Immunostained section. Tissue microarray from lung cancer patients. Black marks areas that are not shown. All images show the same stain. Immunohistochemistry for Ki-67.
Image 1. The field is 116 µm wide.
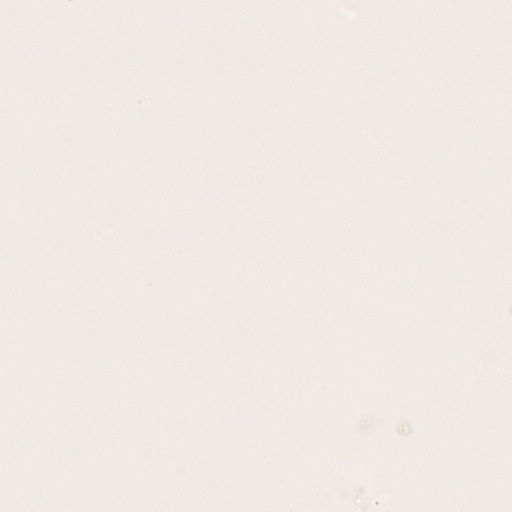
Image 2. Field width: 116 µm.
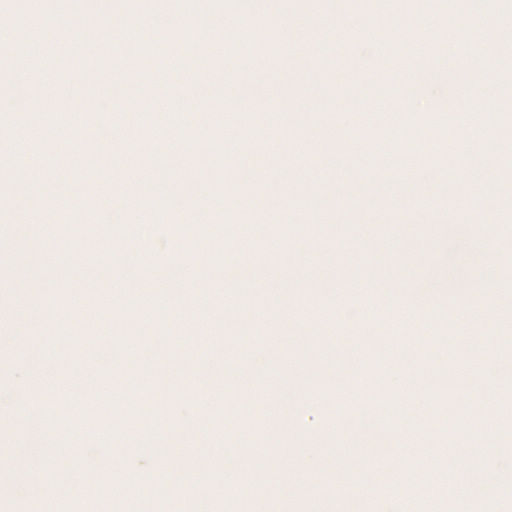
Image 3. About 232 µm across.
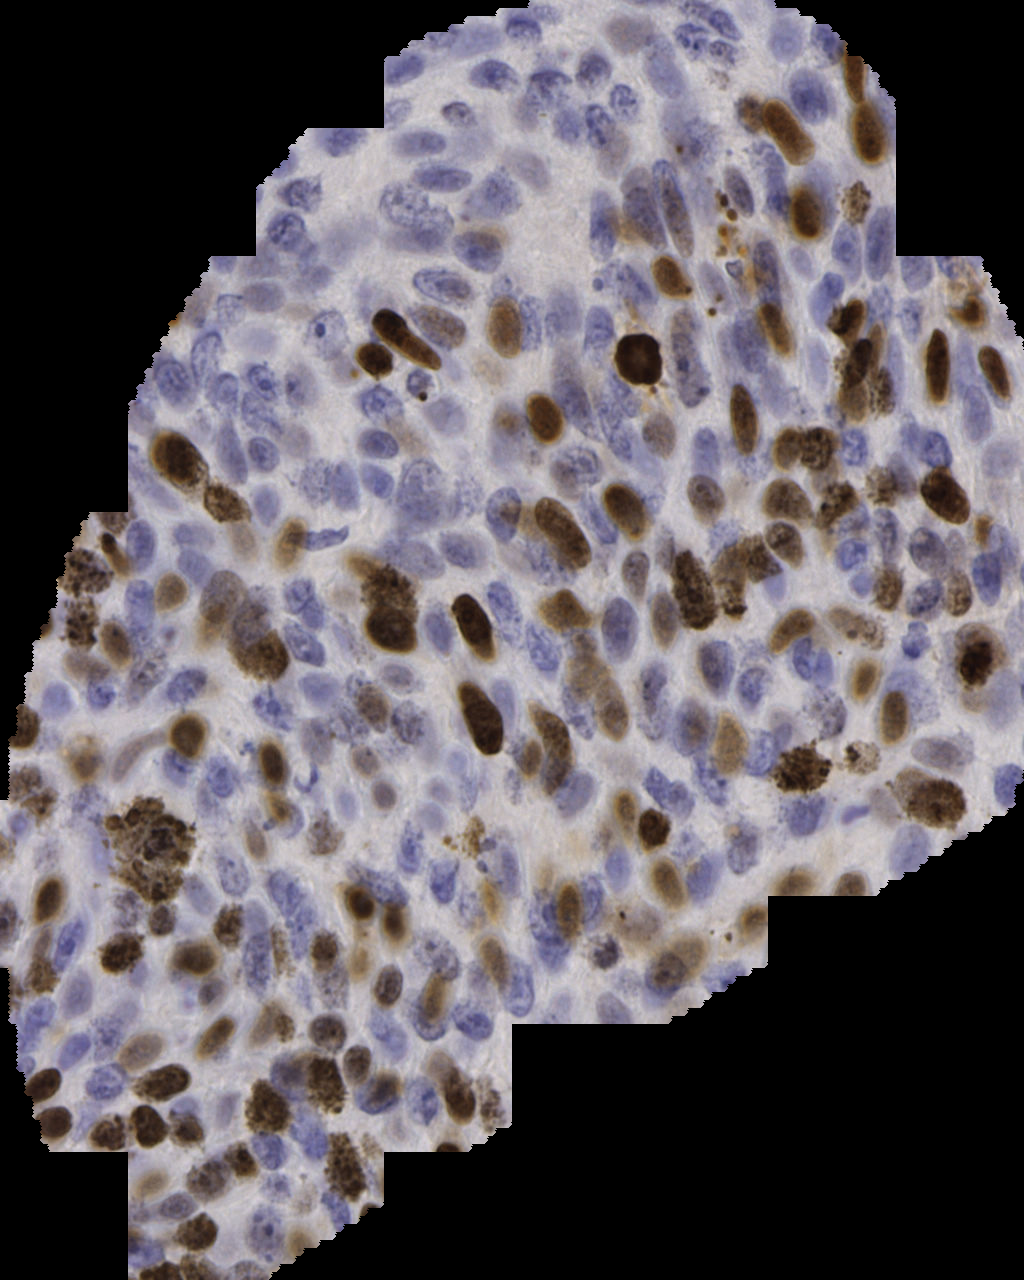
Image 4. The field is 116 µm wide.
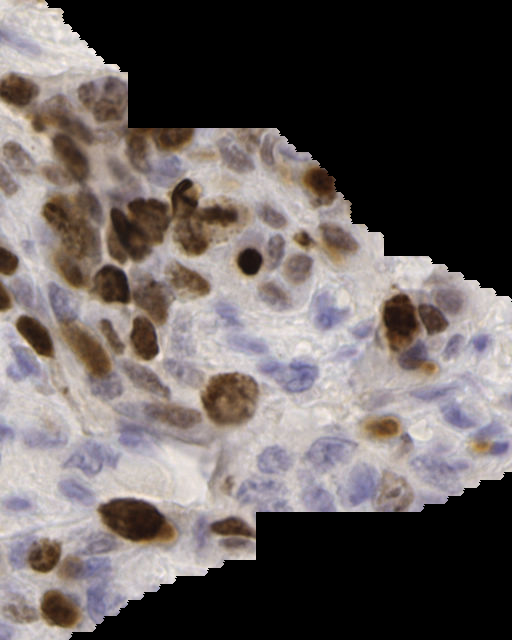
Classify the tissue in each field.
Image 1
Background.
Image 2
Background.
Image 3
Tumor.
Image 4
Tumor.